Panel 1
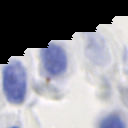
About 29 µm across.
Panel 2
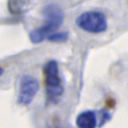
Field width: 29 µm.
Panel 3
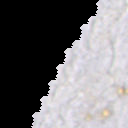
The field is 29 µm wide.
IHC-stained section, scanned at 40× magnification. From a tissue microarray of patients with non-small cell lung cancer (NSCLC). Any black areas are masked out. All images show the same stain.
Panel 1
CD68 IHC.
Alveoli.
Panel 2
Alveoli.
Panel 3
The region was marked as necrosis.